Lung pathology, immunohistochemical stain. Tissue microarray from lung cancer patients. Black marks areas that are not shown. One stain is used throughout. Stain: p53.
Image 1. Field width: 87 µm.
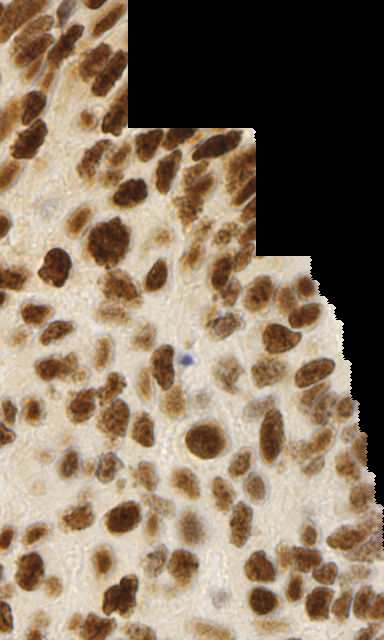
The field consists mainly of tumor tissue.
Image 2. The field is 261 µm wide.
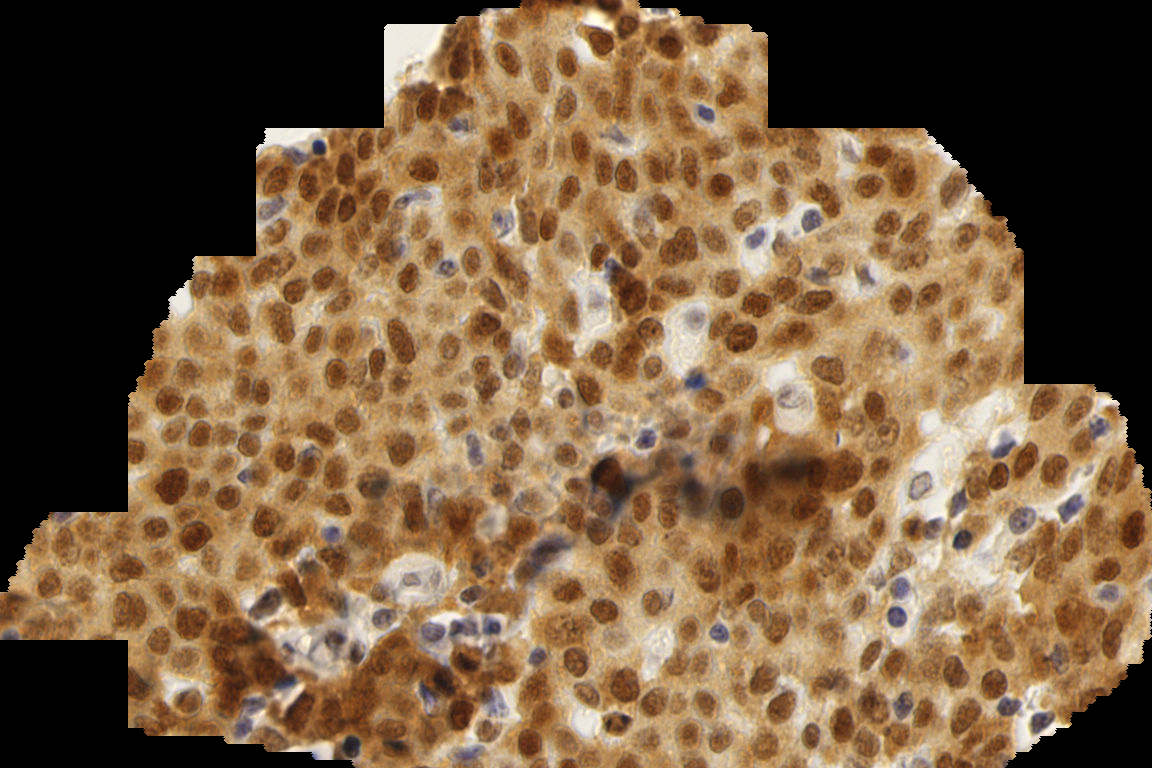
Tumor tissue.
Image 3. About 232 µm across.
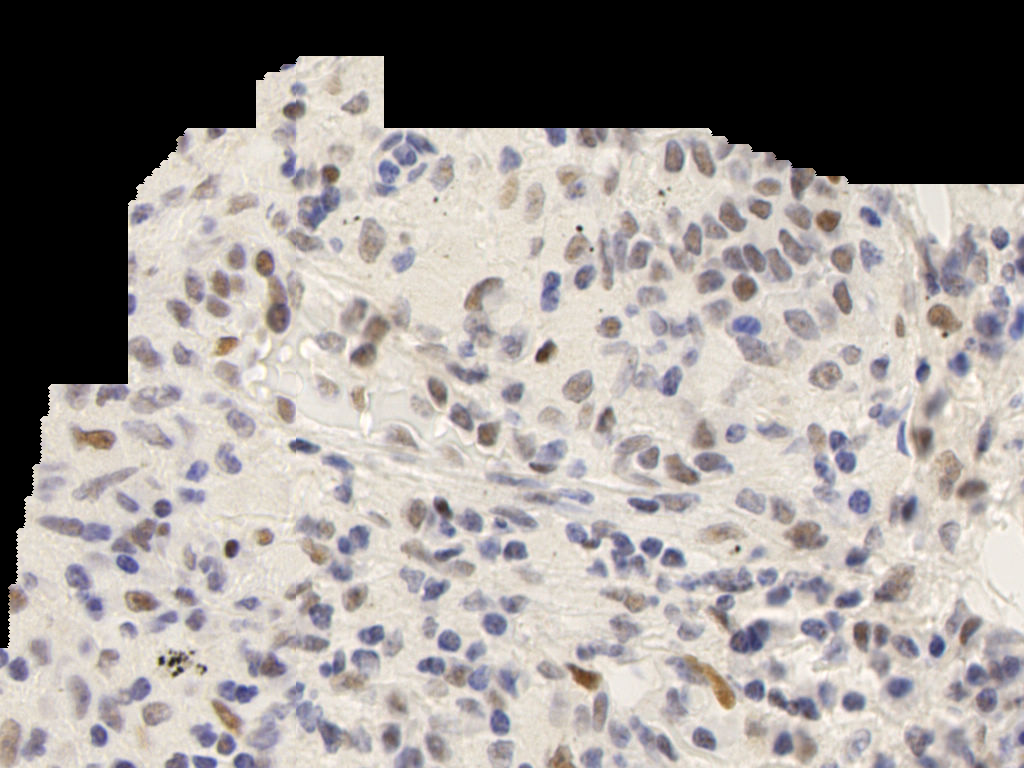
This field shows stroma.